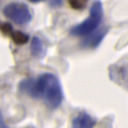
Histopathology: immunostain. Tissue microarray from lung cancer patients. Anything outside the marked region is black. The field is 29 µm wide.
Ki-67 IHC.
{"tissue": "alveoli"}